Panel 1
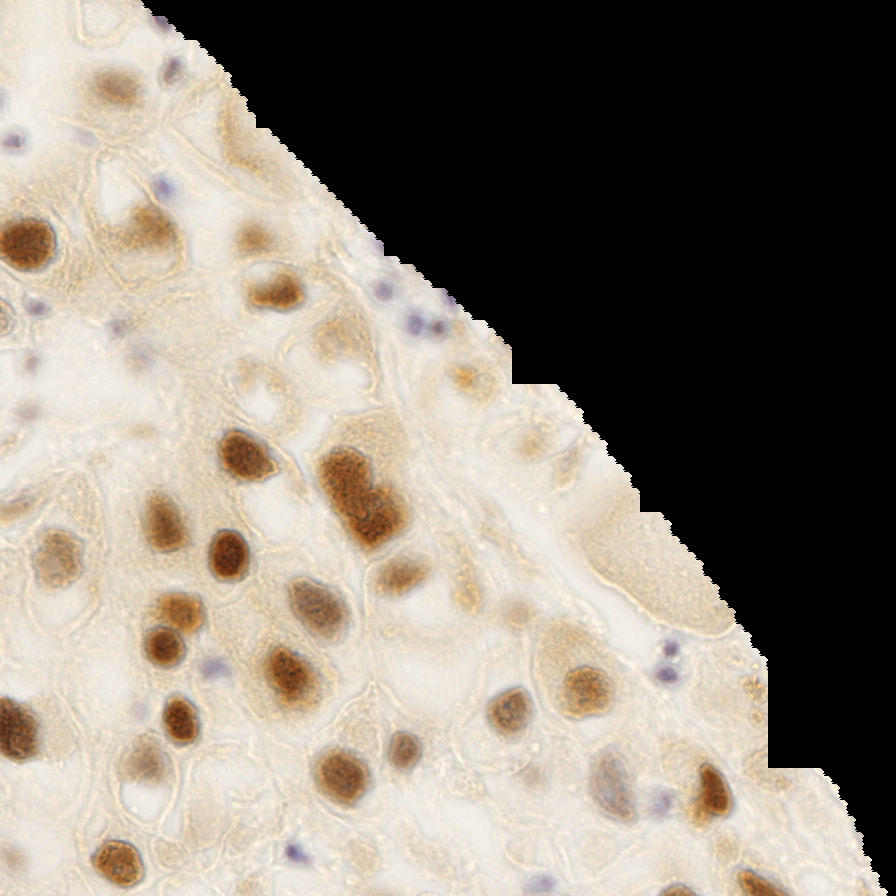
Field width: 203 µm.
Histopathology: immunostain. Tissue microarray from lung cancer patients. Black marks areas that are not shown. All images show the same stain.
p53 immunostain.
This field shows tumor cells.
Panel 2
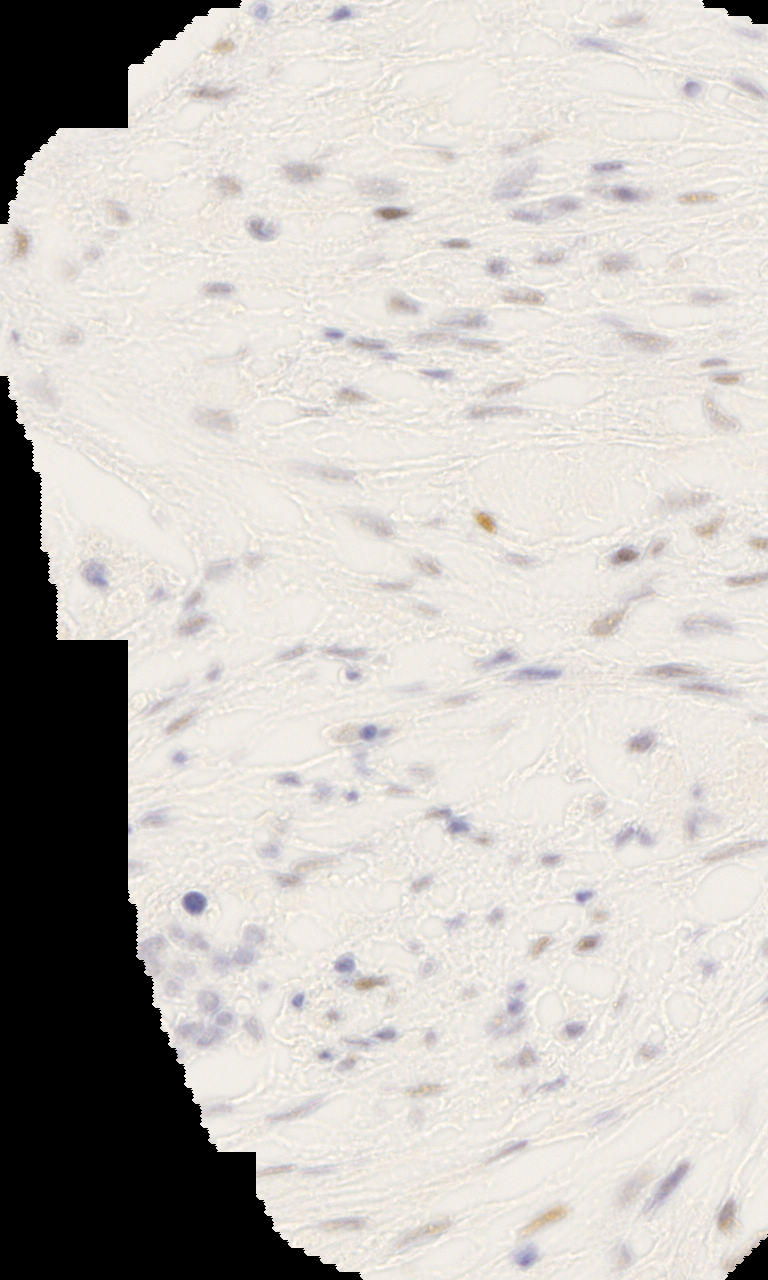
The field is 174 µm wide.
Predominantly stromal tissue.
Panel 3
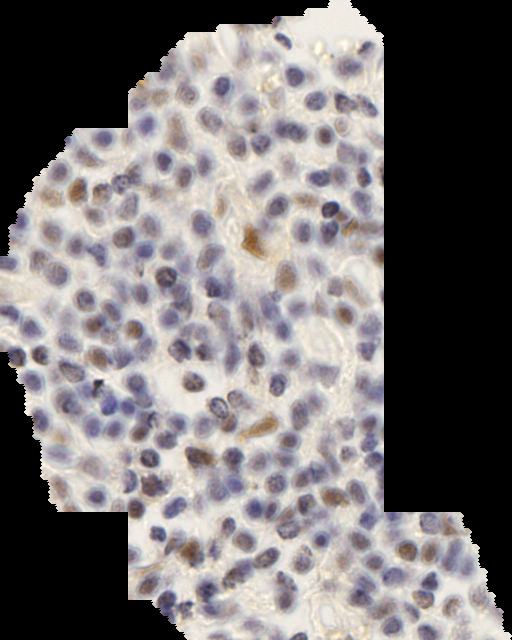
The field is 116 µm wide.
The field consists mainly of immune cells.
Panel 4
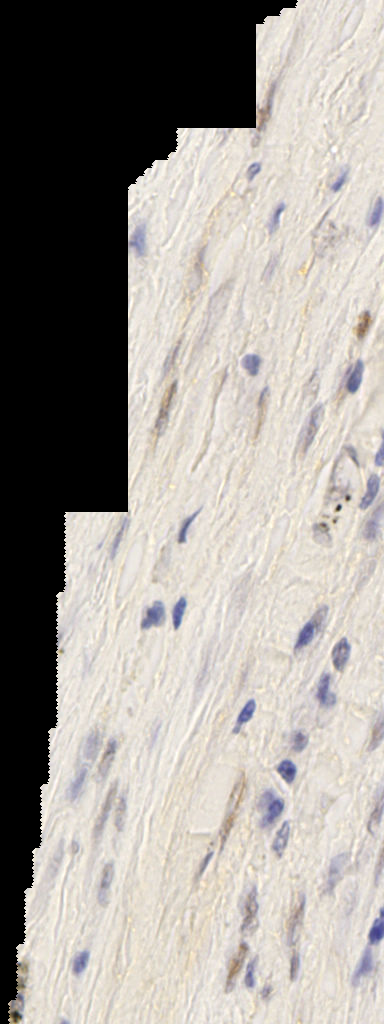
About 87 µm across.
The region was marked as stromal tissue.